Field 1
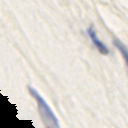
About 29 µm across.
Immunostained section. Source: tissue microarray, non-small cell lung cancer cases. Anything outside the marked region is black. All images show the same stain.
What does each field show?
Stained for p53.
Stroma.
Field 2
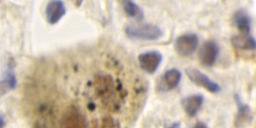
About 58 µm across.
Alveoli.